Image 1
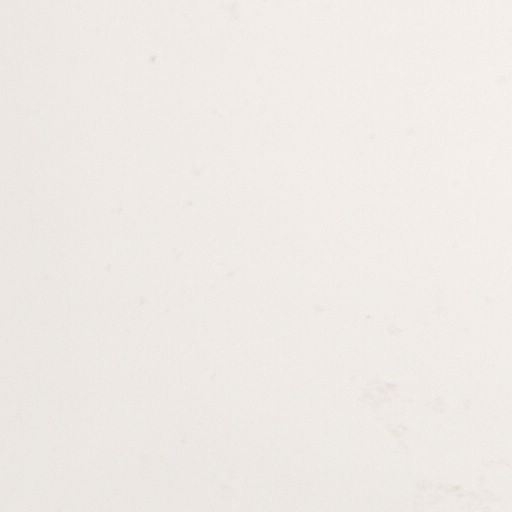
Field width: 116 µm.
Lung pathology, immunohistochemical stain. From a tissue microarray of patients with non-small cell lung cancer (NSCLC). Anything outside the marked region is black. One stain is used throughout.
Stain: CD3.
Background.
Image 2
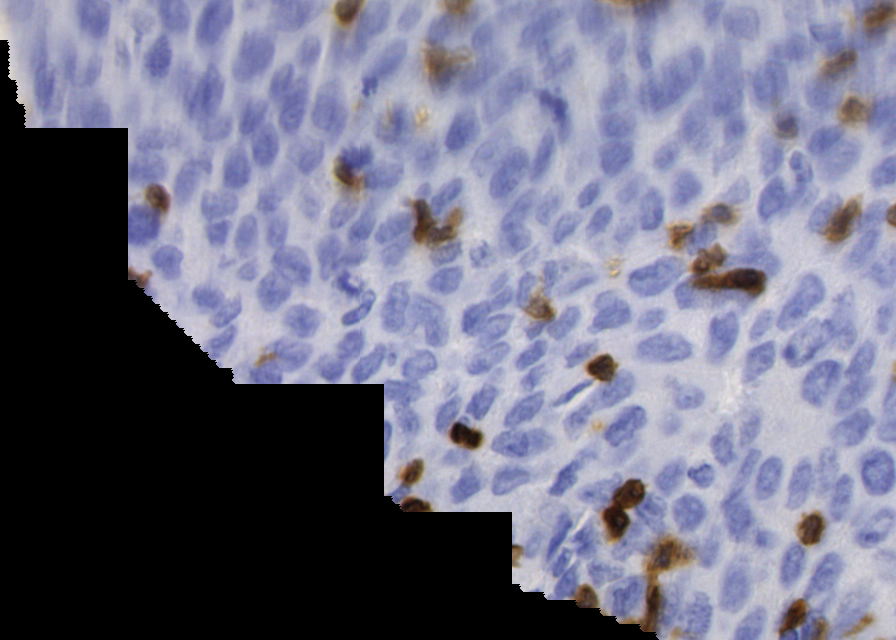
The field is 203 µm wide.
Tissue type: tumor tissue.
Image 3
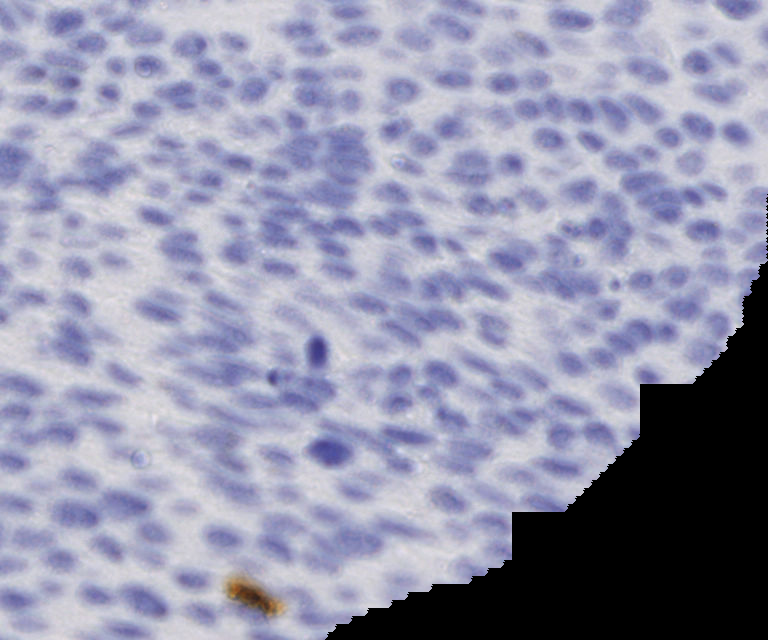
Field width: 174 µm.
Tissue type: tumor tissue.
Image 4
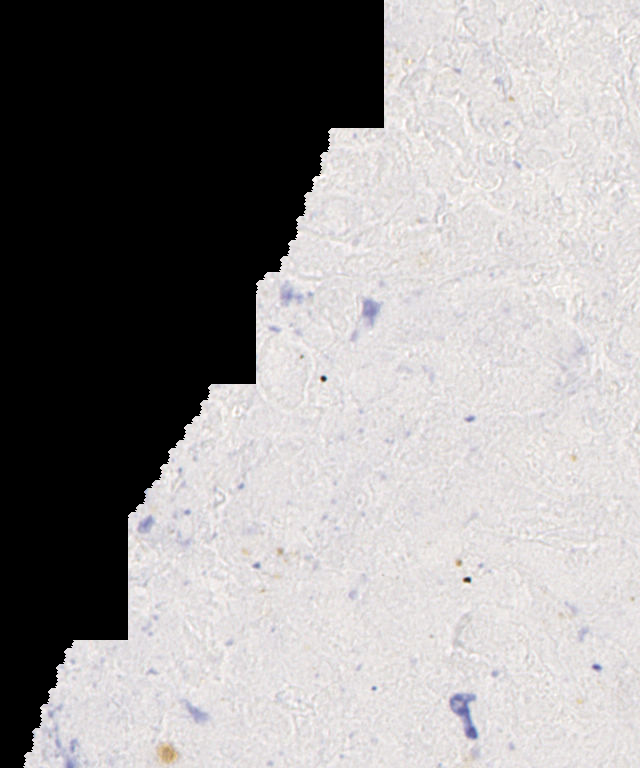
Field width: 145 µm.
Predominantly necrosis.